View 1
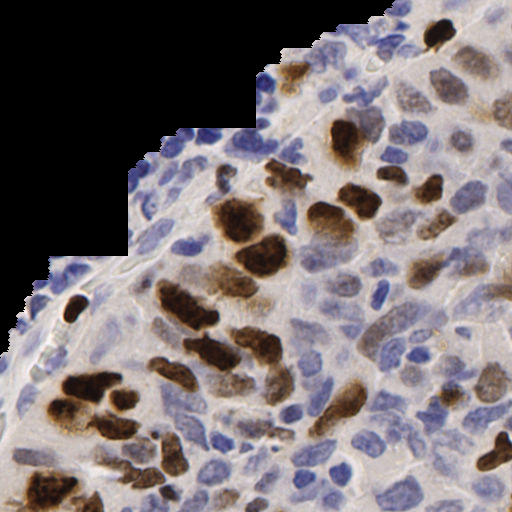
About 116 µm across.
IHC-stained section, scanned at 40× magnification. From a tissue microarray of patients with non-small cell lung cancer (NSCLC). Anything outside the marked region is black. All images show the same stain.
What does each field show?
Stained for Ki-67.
Tumor cells.
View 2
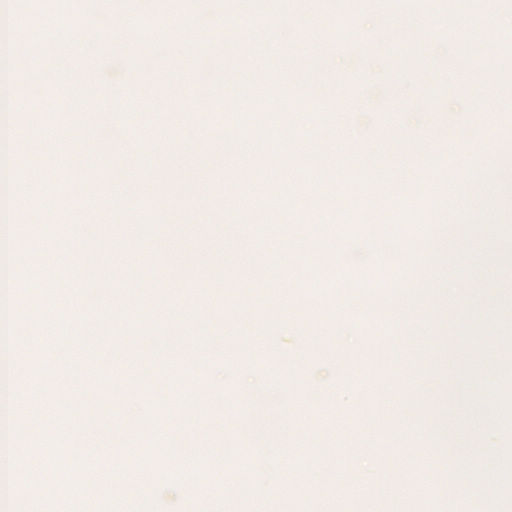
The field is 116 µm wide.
Background.